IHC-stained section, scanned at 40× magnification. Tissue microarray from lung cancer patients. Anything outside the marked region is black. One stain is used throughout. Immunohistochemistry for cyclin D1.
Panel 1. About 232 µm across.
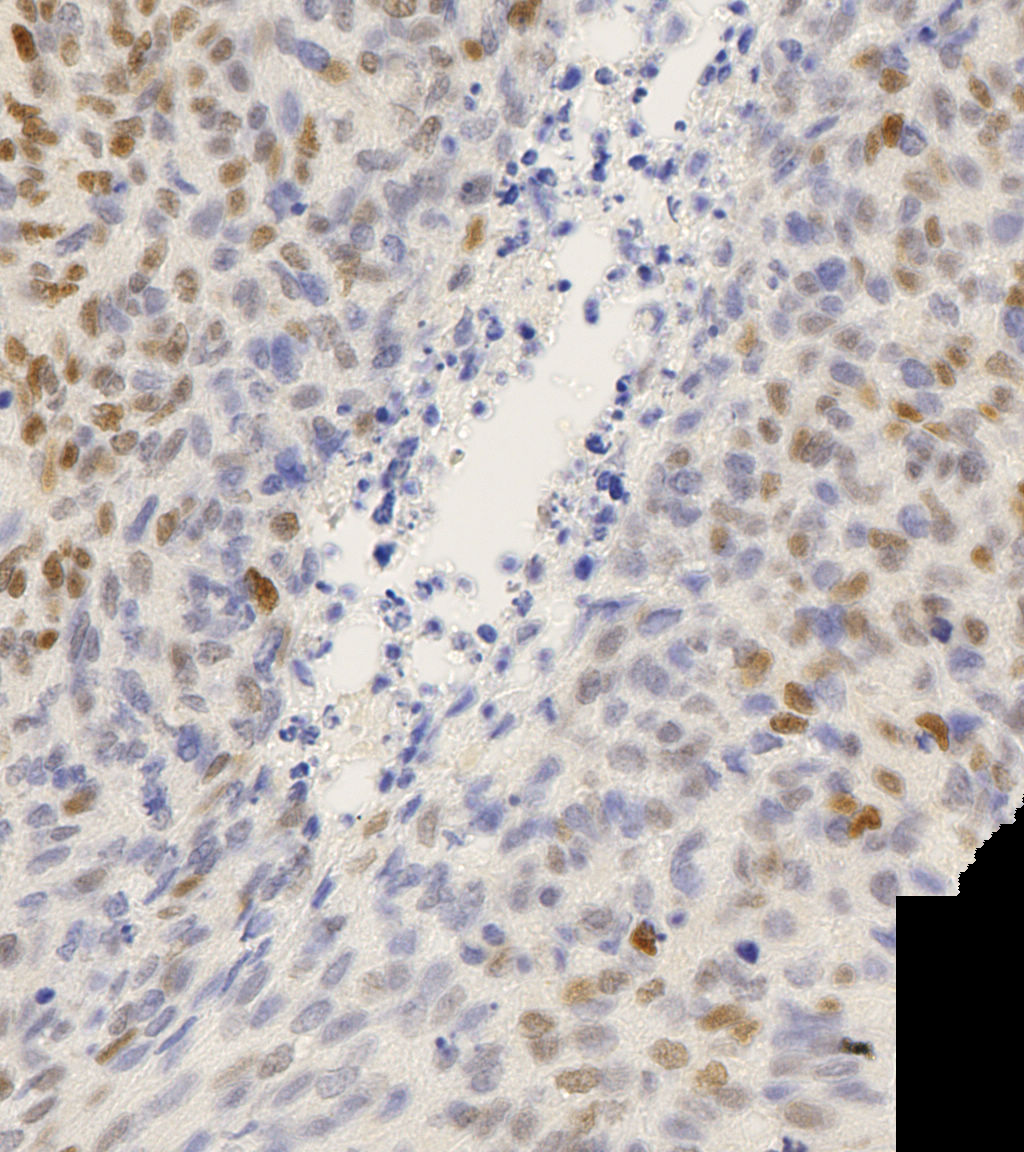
{"tissue": "tumor"}
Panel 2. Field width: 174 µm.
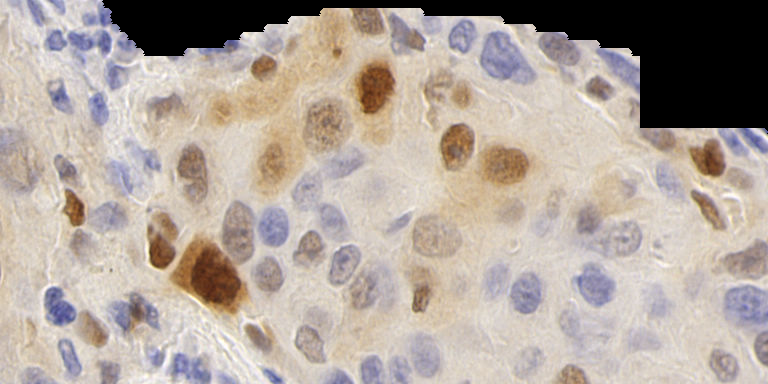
{"tissue": "tumor"}
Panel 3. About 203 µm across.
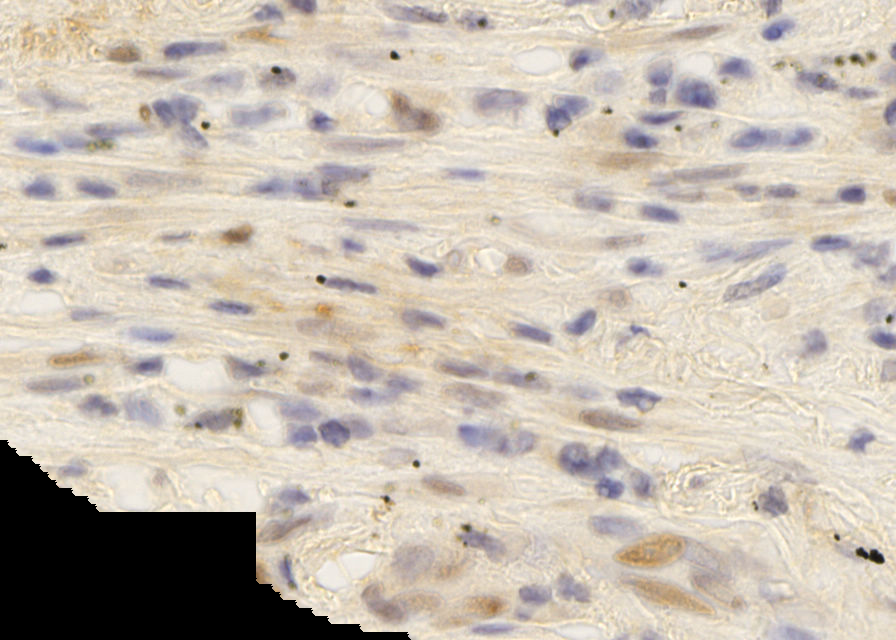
{"tissue": "stroma"}
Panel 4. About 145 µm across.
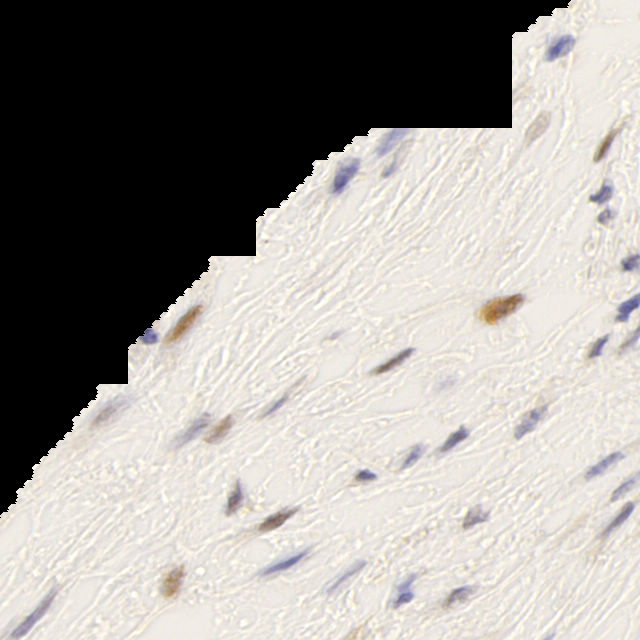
{"tissue": "stroma"}